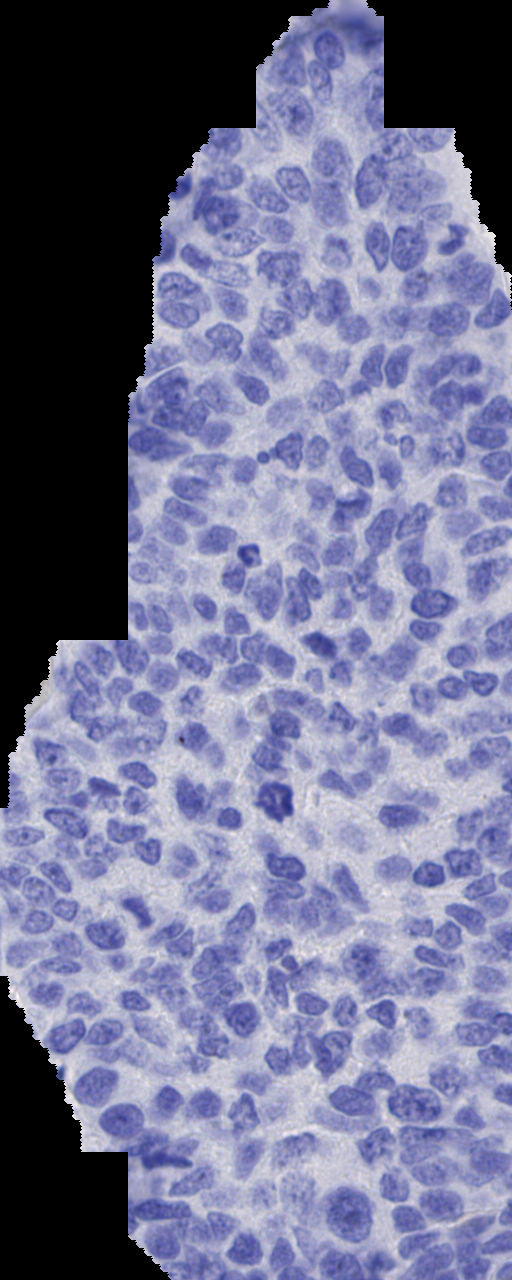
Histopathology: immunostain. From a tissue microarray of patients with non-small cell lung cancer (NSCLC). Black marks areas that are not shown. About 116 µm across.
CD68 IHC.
This field shows tumor cells.